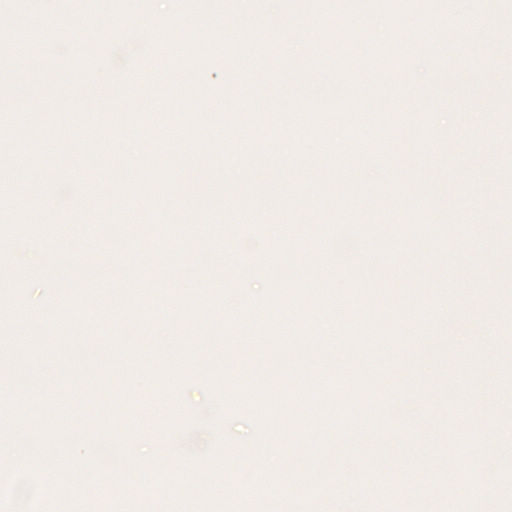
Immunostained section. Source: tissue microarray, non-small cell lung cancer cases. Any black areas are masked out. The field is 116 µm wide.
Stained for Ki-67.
Background.